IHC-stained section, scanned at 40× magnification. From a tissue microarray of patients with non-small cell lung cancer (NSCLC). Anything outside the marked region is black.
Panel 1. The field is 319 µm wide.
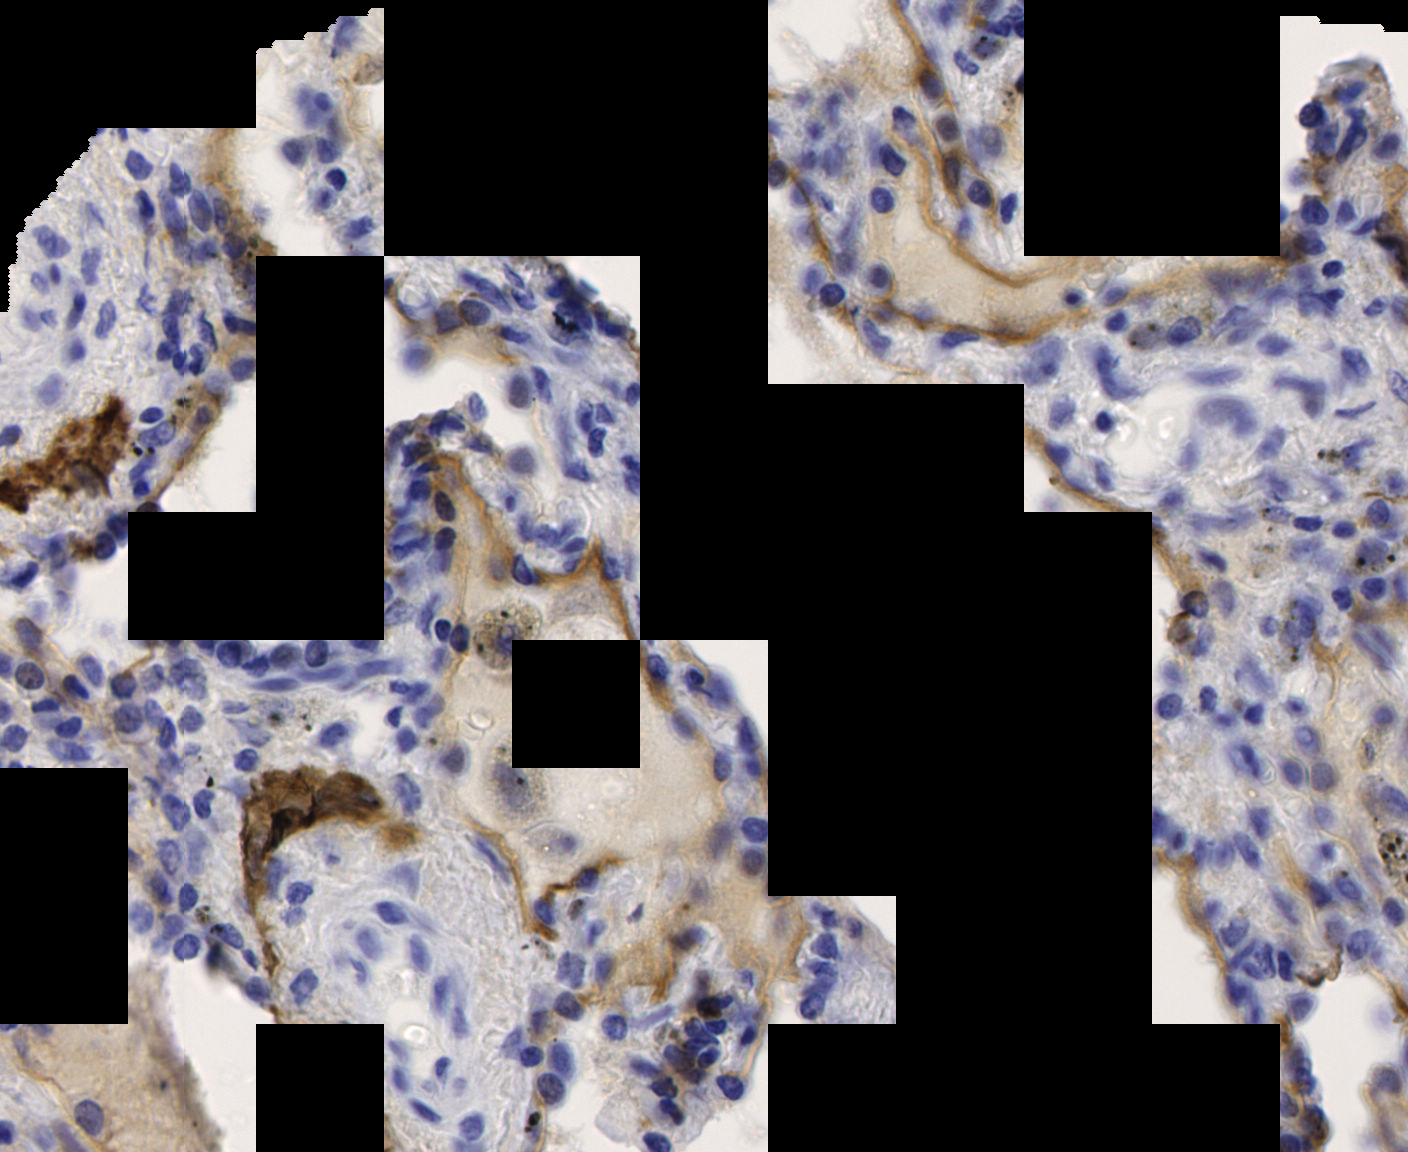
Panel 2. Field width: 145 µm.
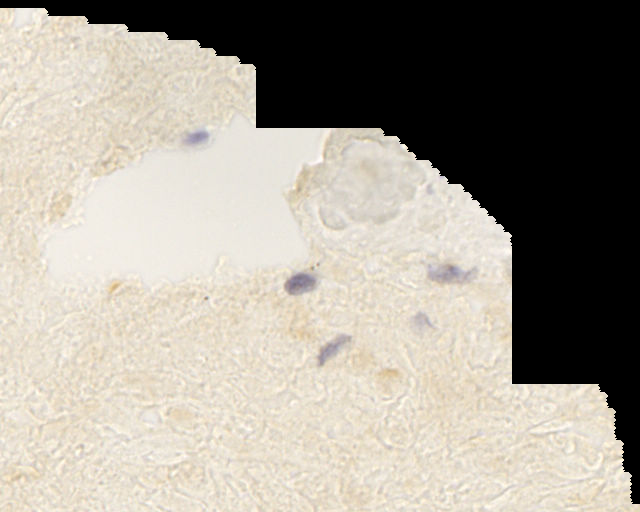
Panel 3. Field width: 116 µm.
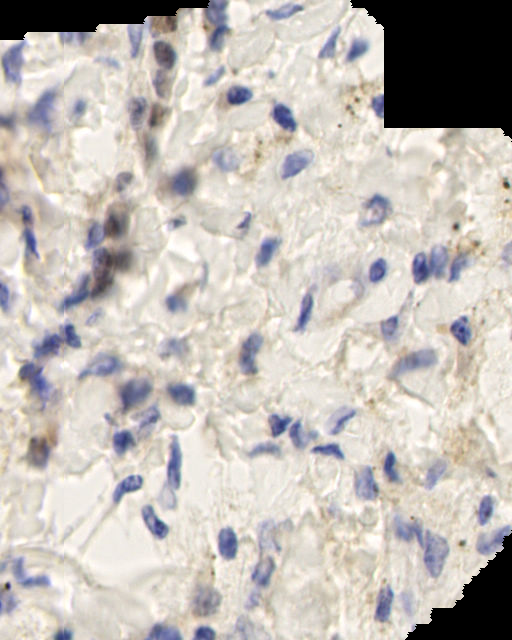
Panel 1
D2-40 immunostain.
Tissue type: alveolar tissue.
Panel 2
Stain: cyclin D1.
This field shows necrotic tissue.
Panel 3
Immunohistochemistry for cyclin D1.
Stromal tissue.